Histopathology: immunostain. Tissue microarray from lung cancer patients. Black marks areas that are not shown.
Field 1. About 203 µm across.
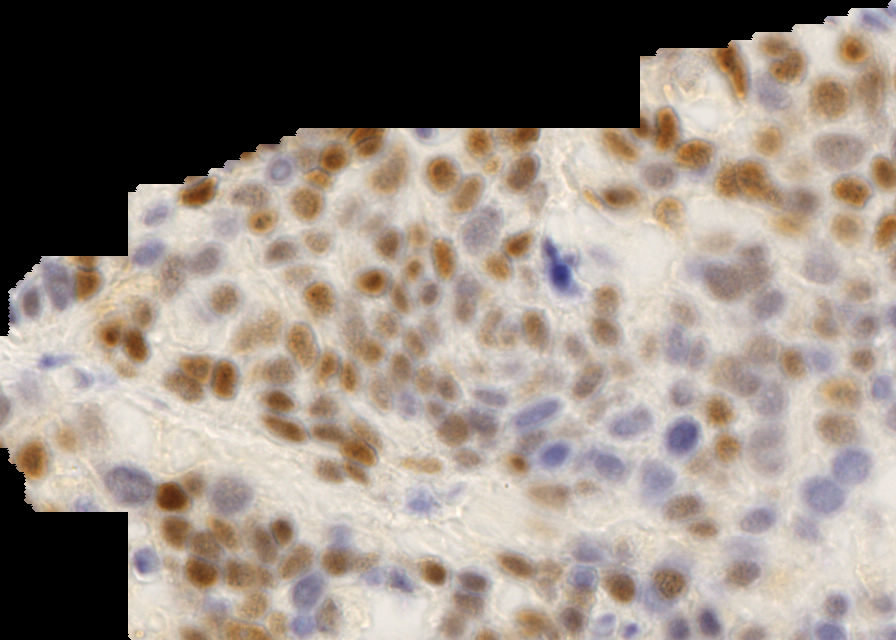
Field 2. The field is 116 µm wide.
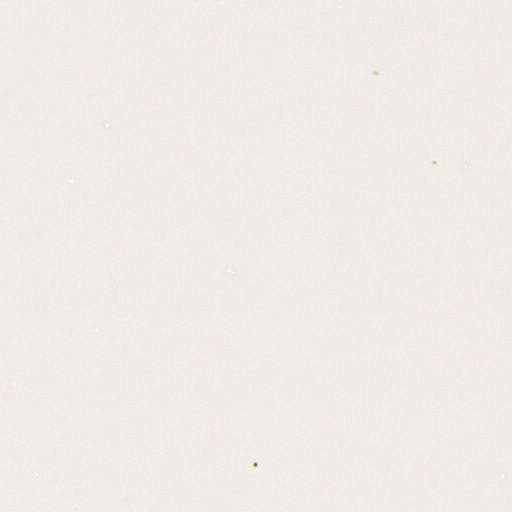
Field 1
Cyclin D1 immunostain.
The region was marked as tumor.
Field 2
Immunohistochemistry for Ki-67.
Tissue type: background.